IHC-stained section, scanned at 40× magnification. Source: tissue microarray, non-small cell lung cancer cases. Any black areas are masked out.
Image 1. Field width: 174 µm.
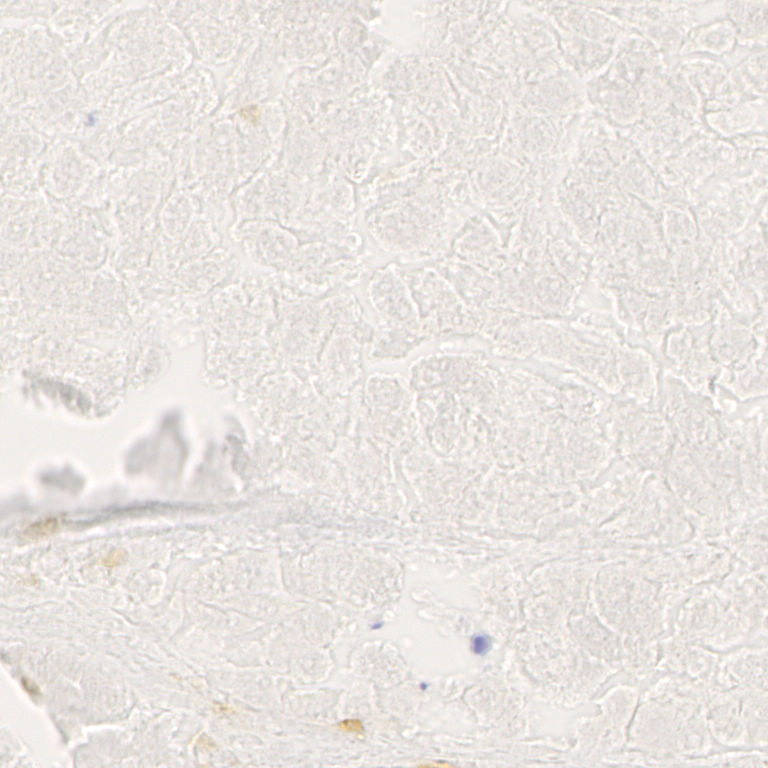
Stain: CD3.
This field shows necrotic tissue.
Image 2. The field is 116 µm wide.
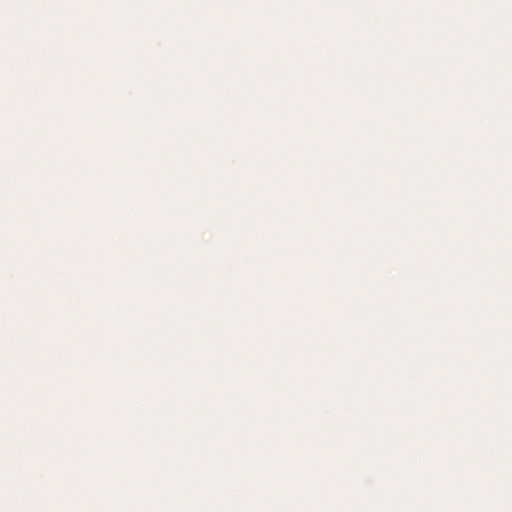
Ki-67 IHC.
Tissue type: background.
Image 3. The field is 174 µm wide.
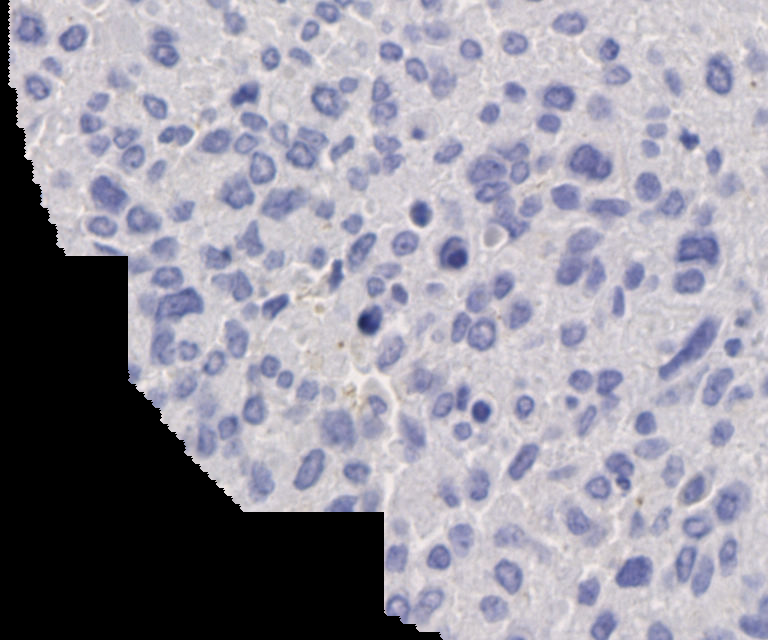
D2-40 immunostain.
The field consists mainly of tumor cells.
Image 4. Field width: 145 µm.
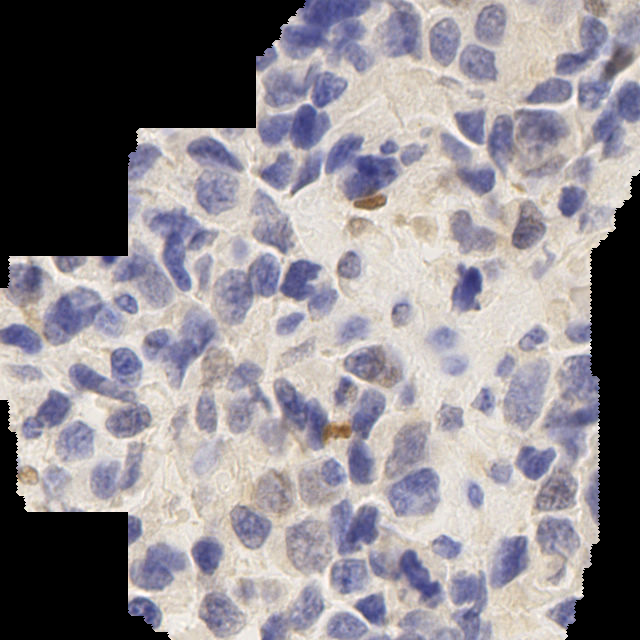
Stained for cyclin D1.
This field shows tumor cells.